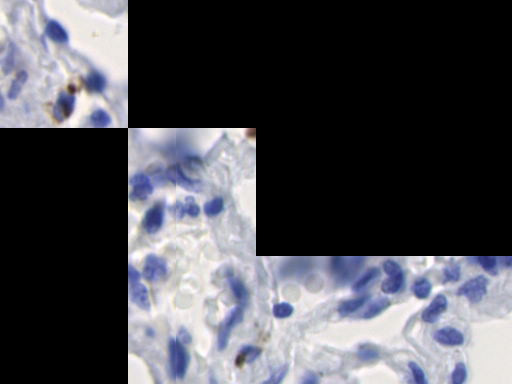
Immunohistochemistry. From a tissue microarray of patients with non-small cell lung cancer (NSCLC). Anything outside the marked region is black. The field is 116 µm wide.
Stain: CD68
Tissue: alveoli